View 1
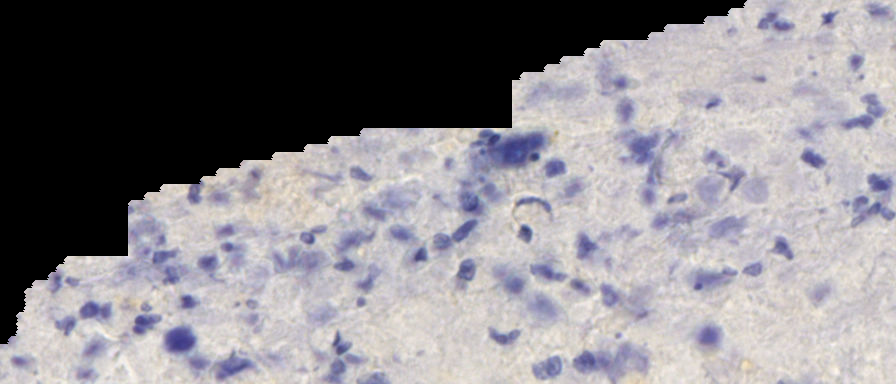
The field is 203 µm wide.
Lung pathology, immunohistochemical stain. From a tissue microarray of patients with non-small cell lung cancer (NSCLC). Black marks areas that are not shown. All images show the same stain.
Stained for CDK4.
{"tissue": "stroma"}
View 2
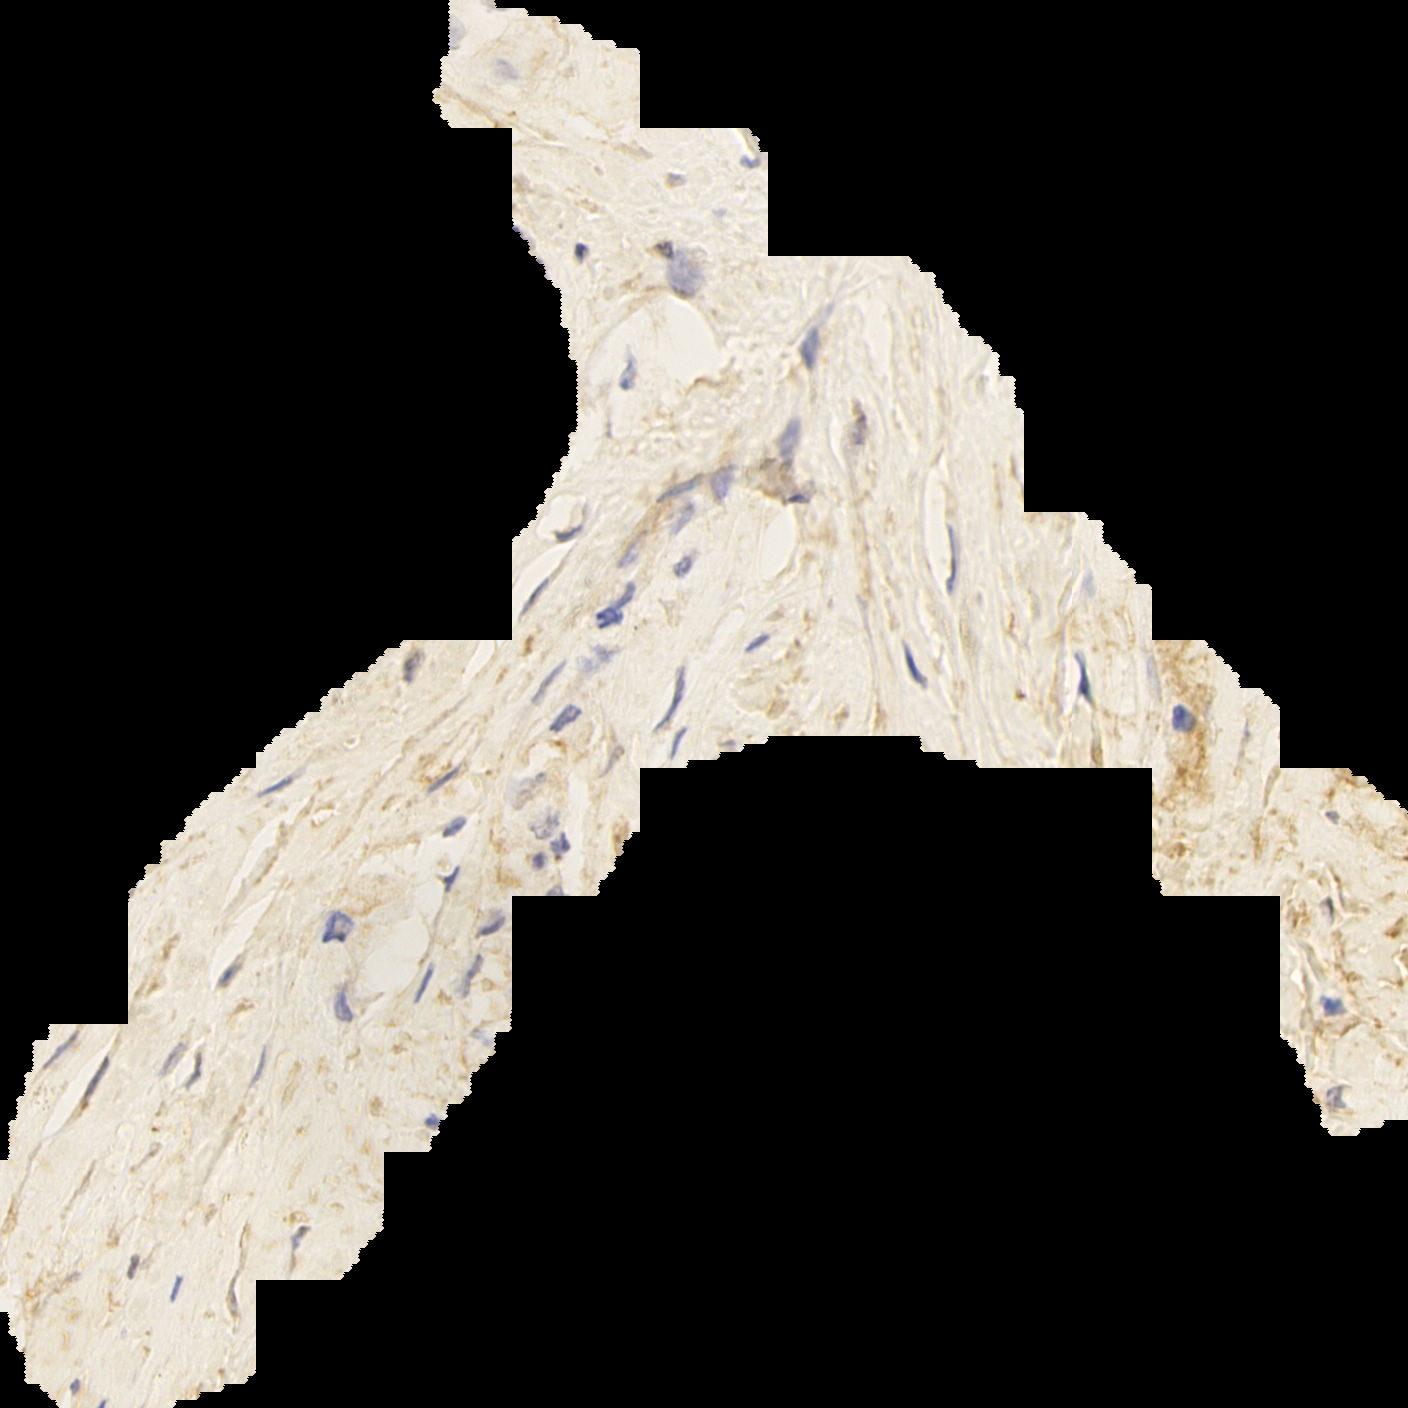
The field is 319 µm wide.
{"tissue": "stroma"}
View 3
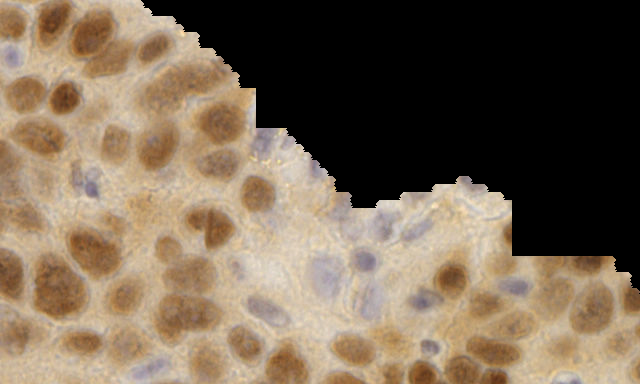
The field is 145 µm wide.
{"tissue": "tumor"}